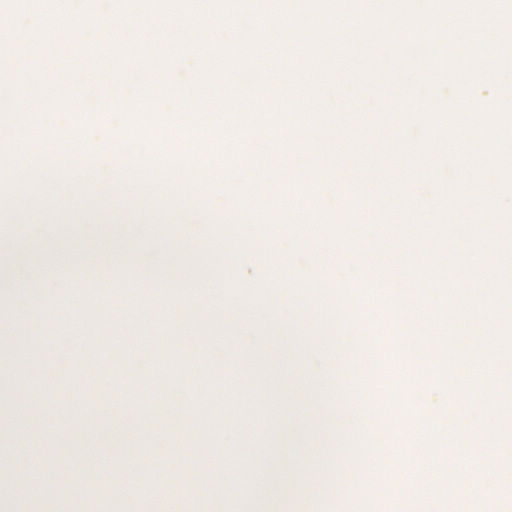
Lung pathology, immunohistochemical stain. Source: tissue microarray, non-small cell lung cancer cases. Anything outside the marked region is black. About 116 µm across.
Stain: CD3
Tissue: background